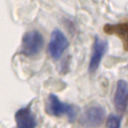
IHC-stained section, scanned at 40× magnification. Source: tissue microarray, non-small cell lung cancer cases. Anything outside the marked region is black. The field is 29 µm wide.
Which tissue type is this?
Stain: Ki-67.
Alveoli.